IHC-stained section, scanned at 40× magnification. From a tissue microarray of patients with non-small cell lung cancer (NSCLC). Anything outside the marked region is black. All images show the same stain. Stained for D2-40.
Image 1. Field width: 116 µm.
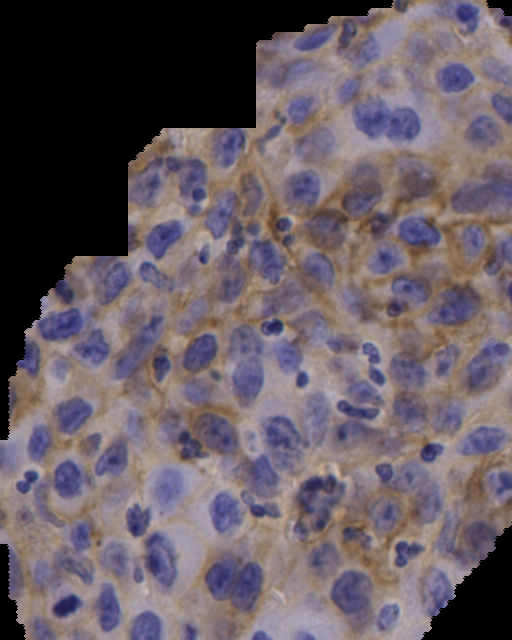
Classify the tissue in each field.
Tumor.
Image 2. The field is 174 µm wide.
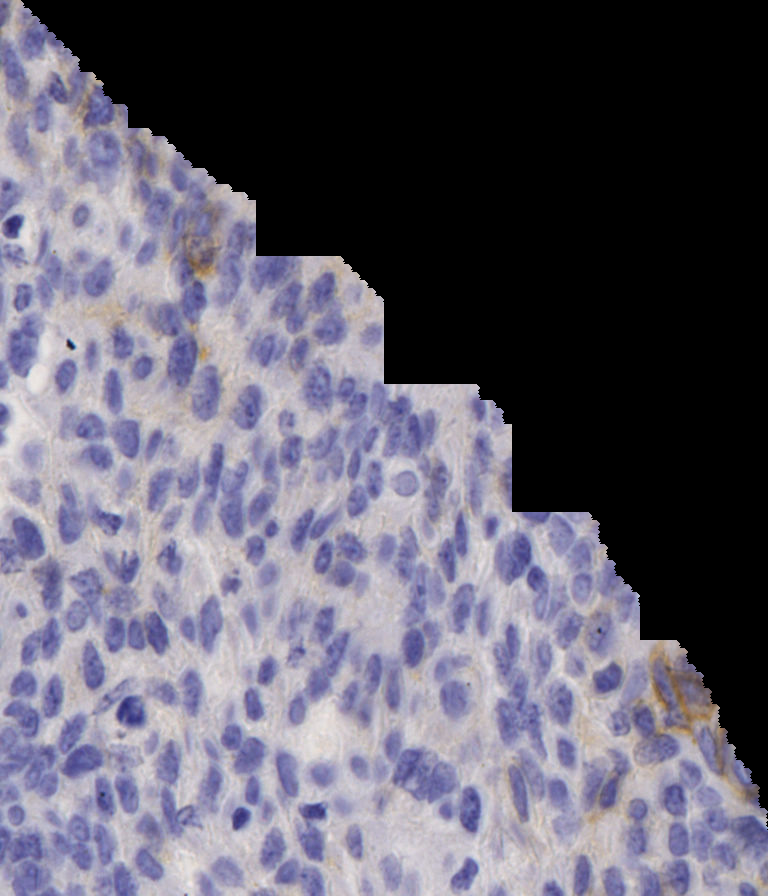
Tumor.